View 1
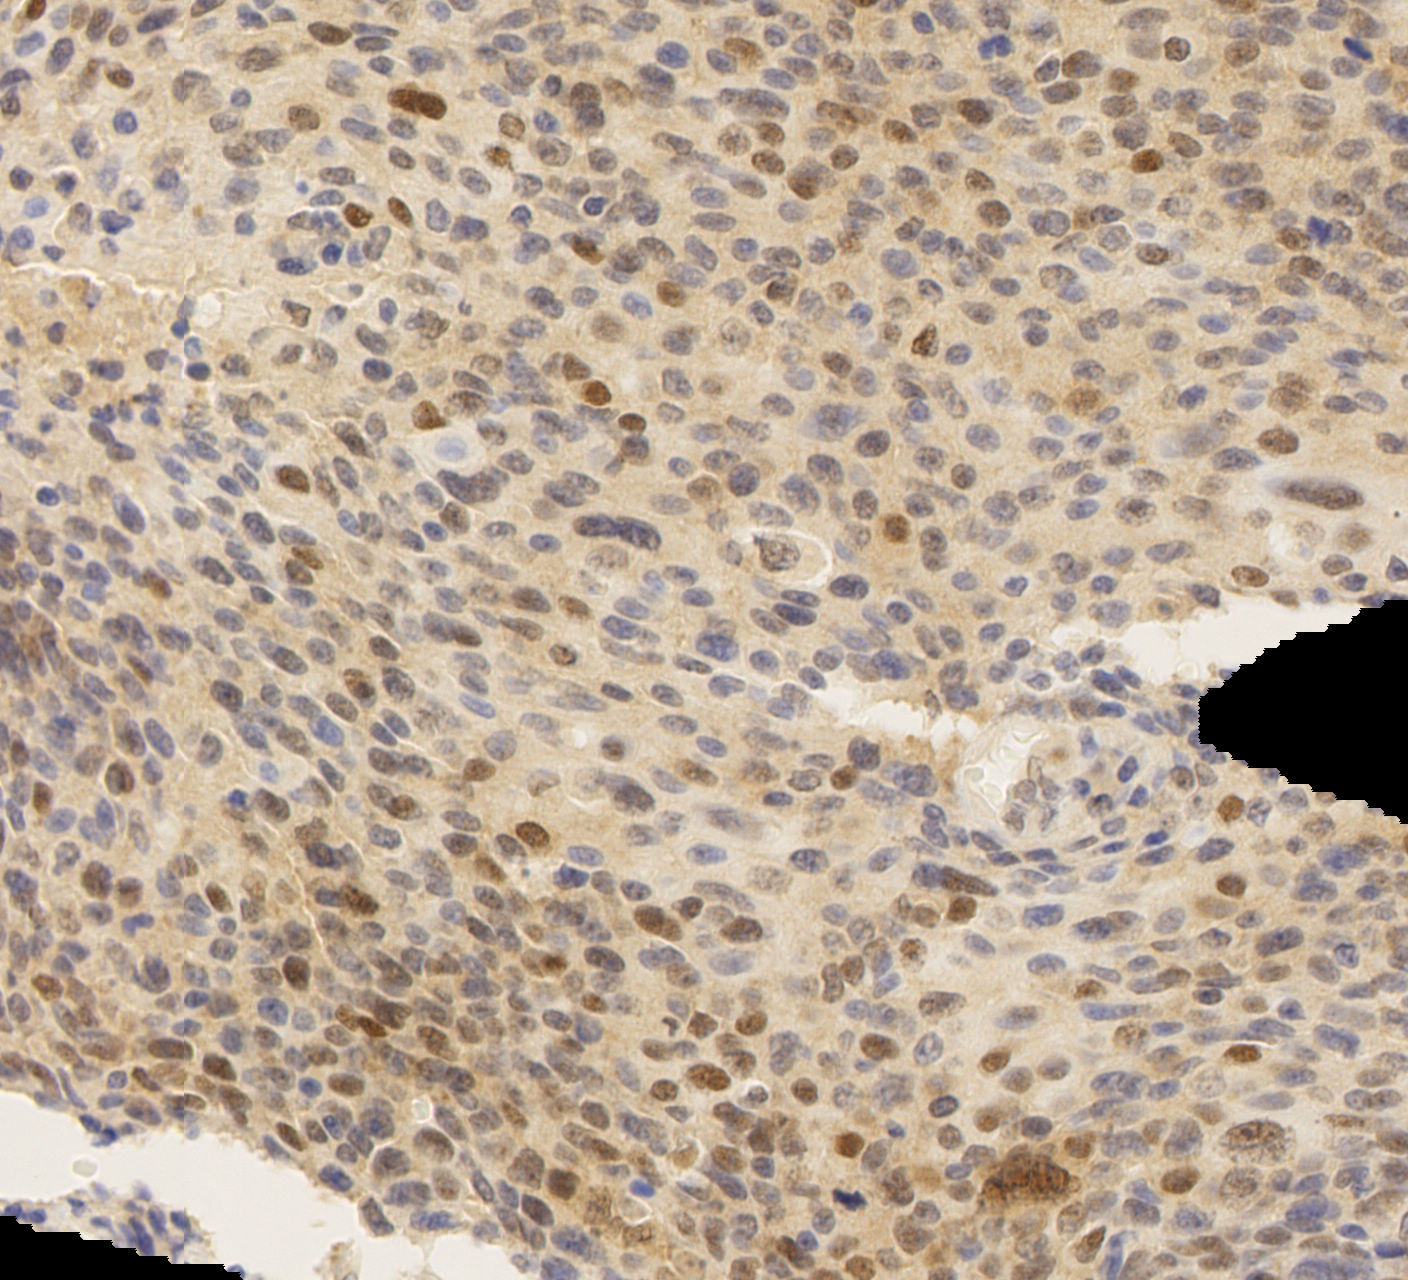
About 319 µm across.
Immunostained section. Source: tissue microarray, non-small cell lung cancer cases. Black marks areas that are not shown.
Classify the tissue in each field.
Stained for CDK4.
Tumor tissue.
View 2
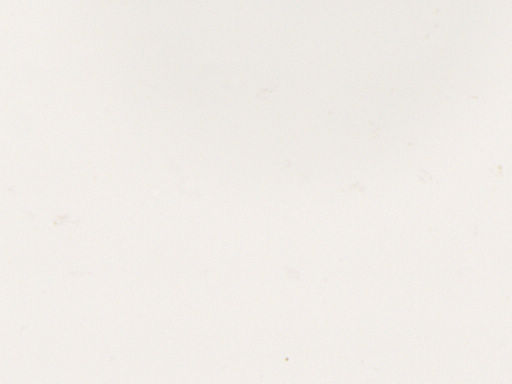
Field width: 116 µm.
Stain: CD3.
Background.